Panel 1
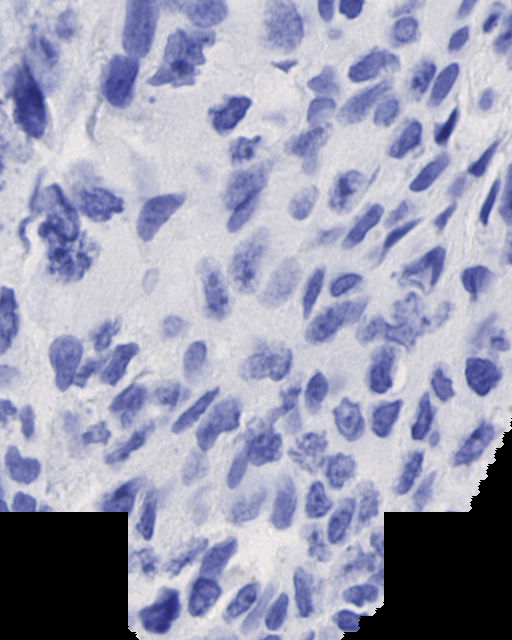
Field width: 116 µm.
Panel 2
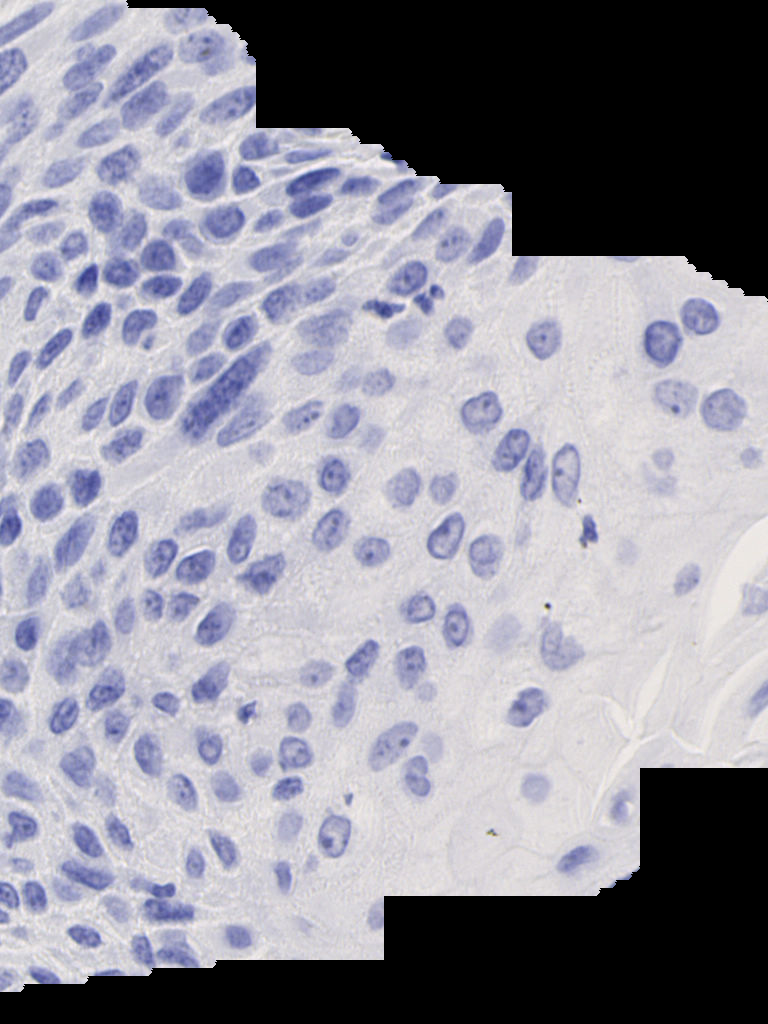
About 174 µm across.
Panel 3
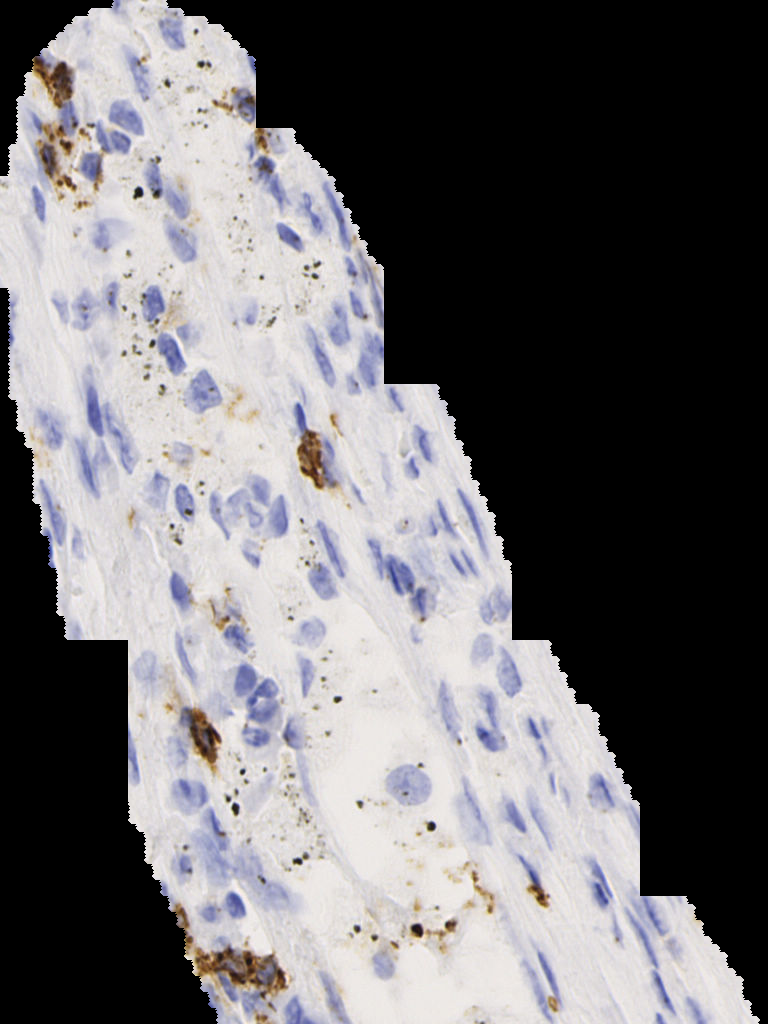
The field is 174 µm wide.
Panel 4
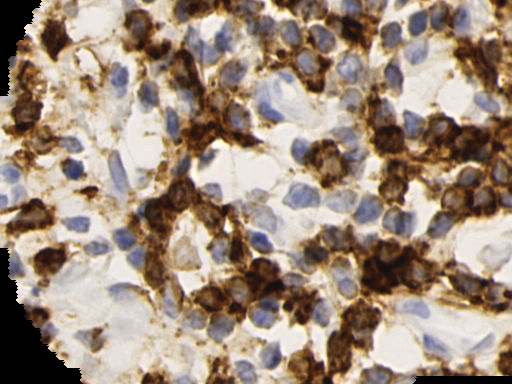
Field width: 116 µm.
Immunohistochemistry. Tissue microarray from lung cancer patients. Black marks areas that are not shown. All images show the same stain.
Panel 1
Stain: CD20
Tissue: tumor
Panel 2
Tissue: tumor
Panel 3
Tissue: stroma
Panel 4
Tissue: immune cells